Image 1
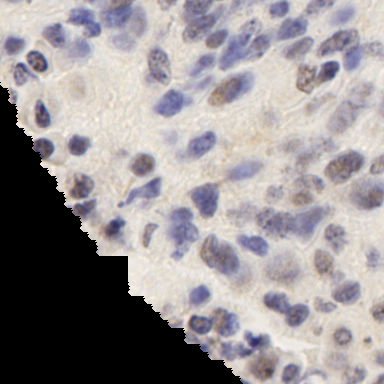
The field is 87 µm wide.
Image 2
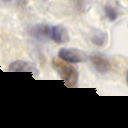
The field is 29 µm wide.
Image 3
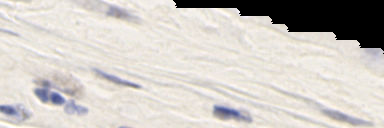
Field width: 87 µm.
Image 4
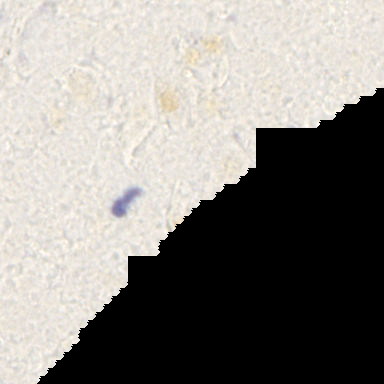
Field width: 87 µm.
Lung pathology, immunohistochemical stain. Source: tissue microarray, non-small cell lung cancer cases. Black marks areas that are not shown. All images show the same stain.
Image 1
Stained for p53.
Tumor cells.
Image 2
Predominantly alveoli.
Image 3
The field consists mainly of stroma.
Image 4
The field consists mainly of necrotic tissue.